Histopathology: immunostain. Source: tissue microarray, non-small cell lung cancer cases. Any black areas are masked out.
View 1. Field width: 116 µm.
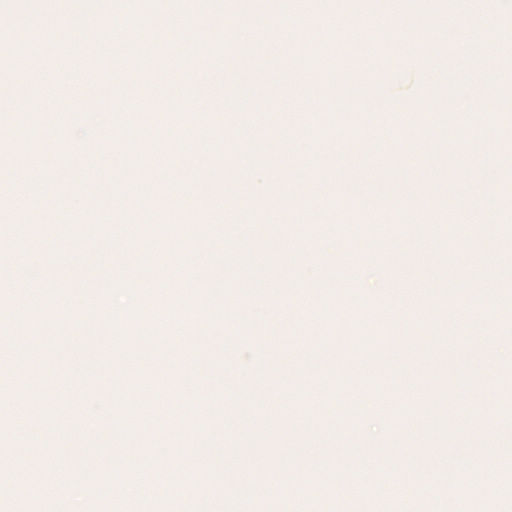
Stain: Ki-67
Tissue: background
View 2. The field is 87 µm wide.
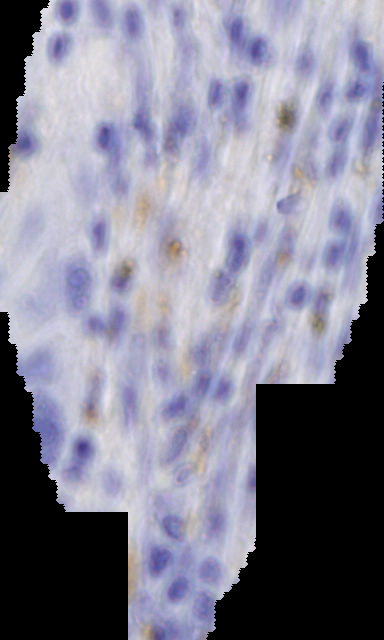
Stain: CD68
Tissue: stroma